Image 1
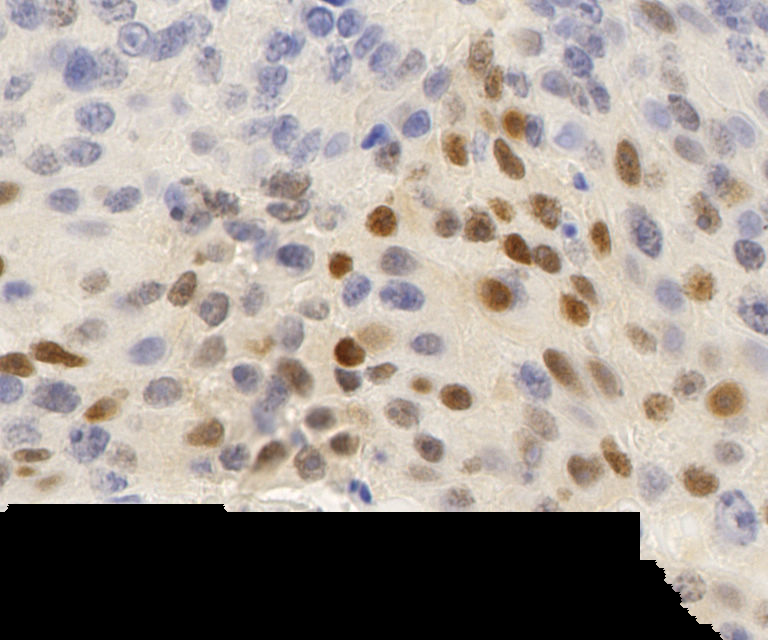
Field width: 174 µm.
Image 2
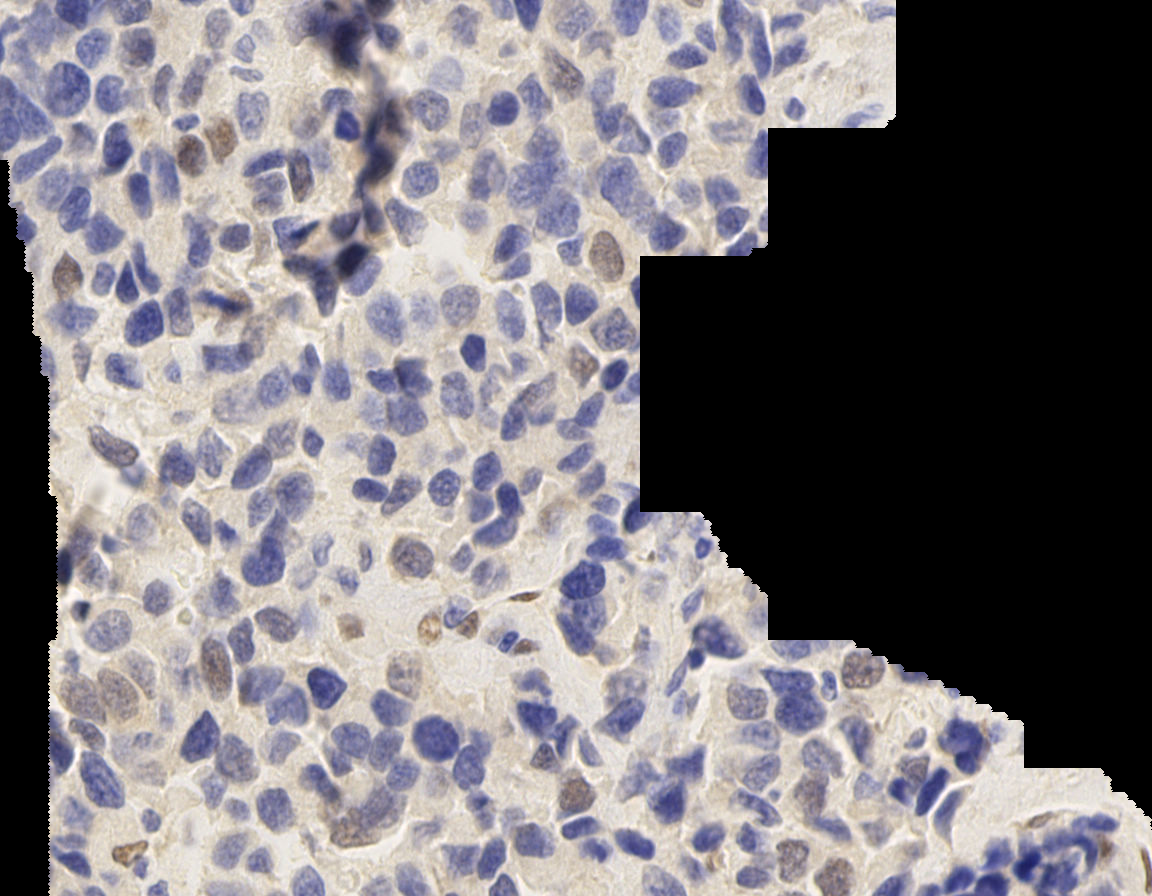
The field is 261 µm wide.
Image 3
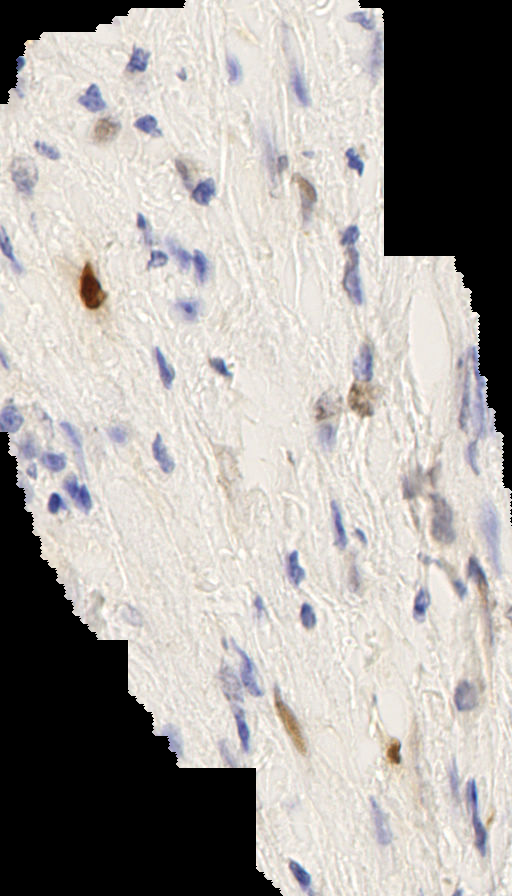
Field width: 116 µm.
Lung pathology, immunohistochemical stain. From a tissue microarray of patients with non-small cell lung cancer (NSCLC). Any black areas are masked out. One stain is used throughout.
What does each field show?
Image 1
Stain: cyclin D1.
Tumor.
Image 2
Tumor.
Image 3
Stroma.